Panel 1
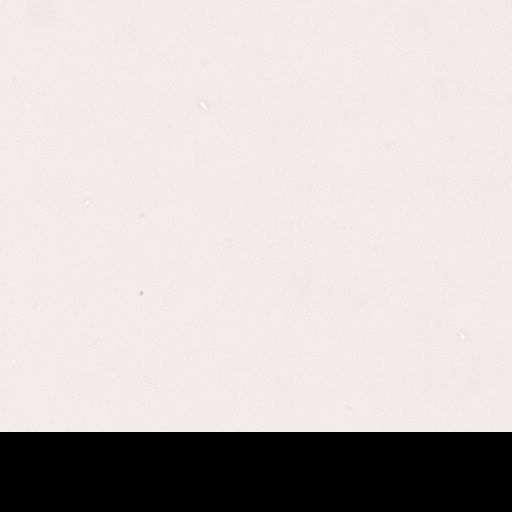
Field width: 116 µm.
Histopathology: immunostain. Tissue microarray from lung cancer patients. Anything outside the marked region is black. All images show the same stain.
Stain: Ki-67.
Background.
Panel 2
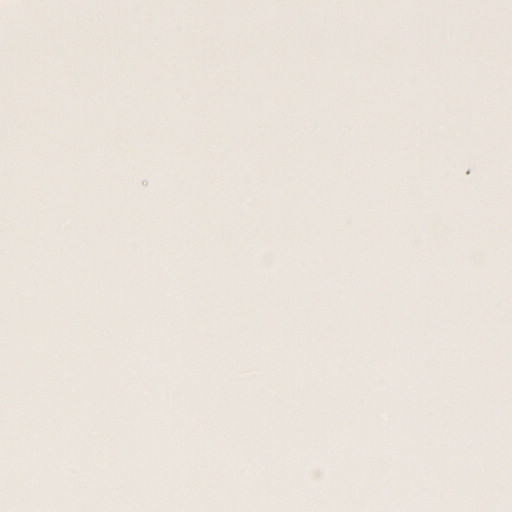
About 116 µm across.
Background.